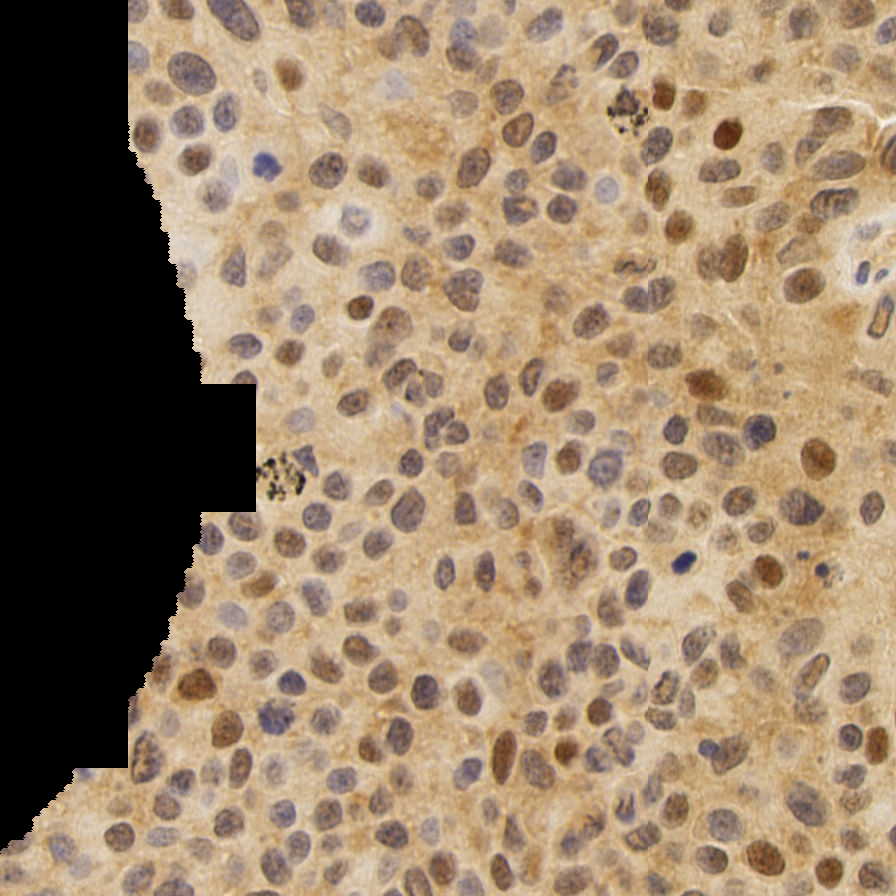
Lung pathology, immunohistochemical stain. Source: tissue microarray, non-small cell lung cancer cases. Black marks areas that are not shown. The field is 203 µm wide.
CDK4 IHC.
Predominantly tumor tissue.